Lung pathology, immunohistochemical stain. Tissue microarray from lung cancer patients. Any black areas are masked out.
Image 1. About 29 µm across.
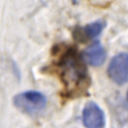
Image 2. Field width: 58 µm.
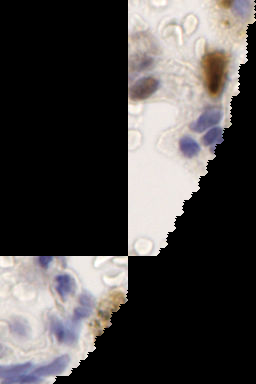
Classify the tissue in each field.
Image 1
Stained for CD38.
Alveoli.
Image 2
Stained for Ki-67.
Alveoli.